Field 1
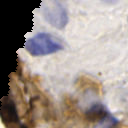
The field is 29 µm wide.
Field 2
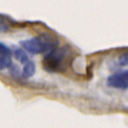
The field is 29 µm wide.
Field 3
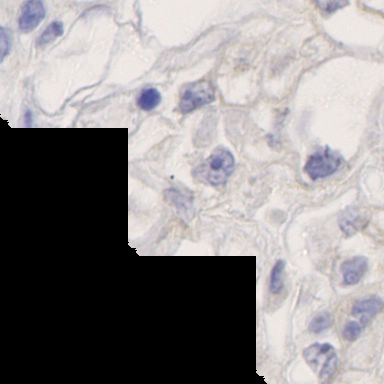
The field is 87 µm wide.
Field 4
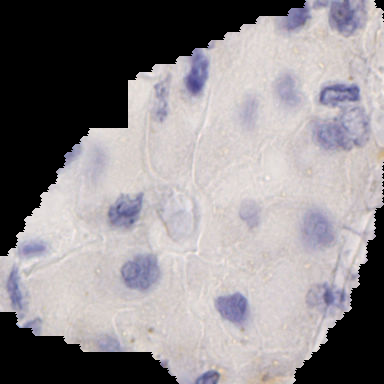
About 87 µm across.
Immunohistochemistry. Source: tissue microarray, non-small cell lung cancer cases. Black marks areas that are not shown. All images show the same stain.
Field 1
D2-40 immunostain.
The region was marked as alveoli.
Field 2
Predominantly alveoli.
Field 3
The field consists mainly of tumor cells.
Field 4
The region was marked as tumor cells.